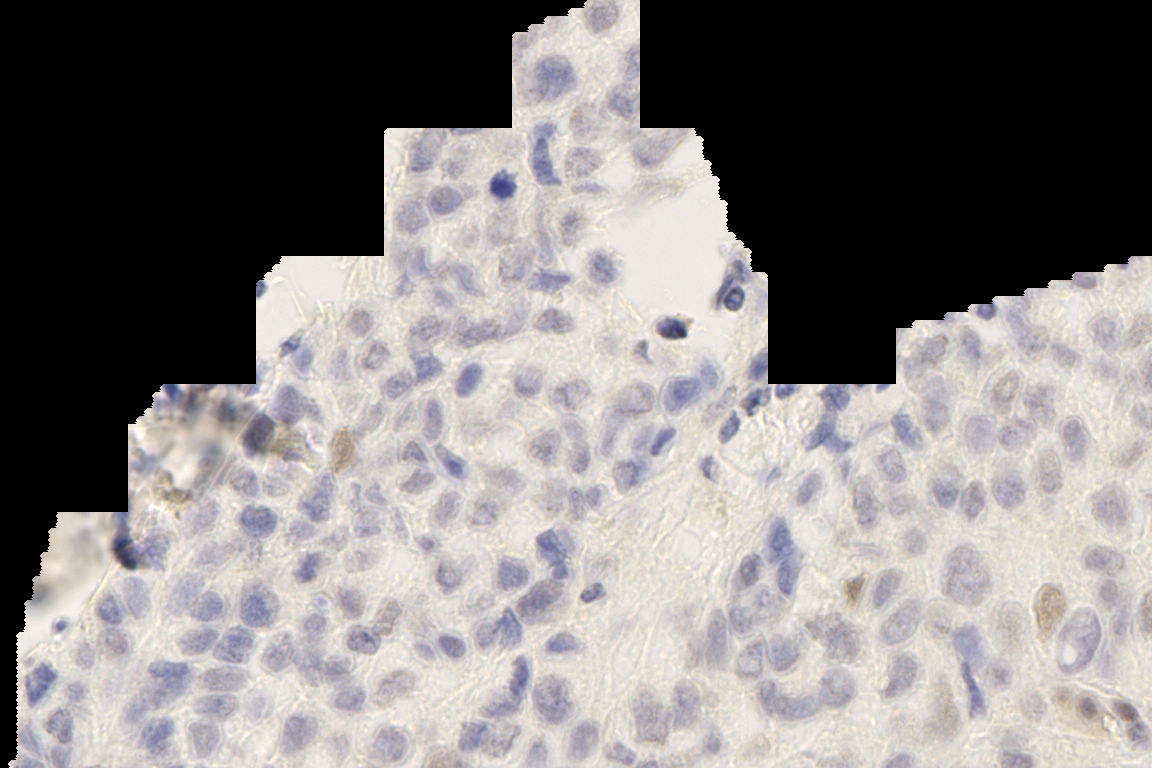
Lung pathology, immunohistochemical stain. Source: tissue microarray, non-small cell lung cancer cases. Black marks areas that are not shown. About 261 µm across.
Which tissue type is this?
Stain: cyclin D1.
Tumor.